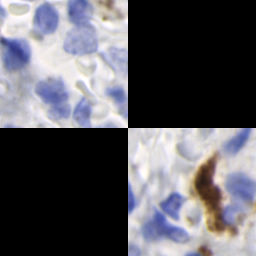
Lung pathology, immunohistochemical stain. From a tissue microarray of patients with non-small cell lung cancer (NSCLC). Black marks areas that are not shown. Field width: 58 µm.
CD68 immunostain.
The region was marked as alveoli.